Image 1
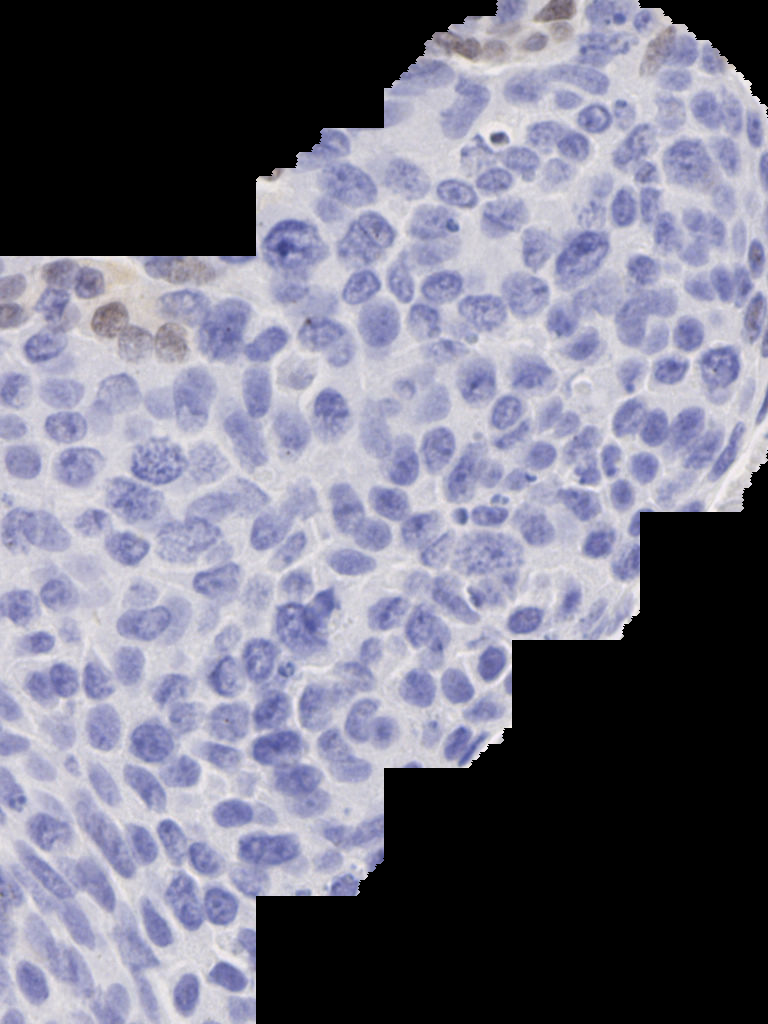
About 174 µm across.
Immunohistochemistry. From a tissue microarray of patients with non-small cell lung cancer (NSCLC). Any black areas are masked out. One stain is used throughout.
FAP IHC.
{"tissue": "tumor"}
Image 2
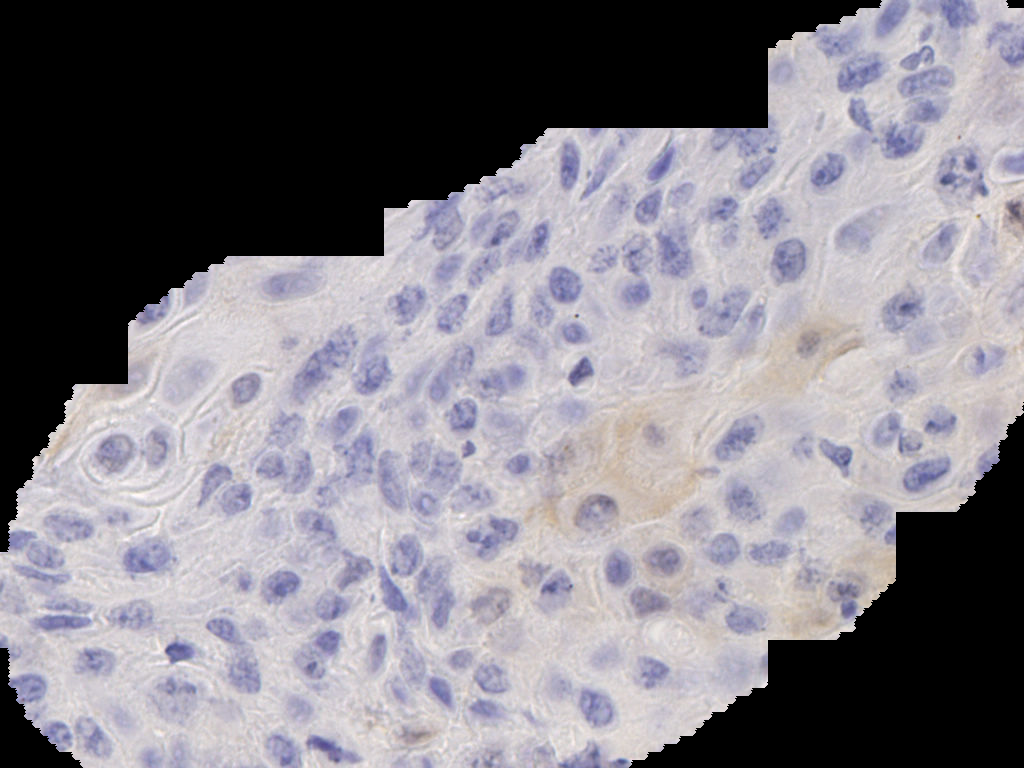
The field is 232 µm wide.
{"tissue": "tumor"}
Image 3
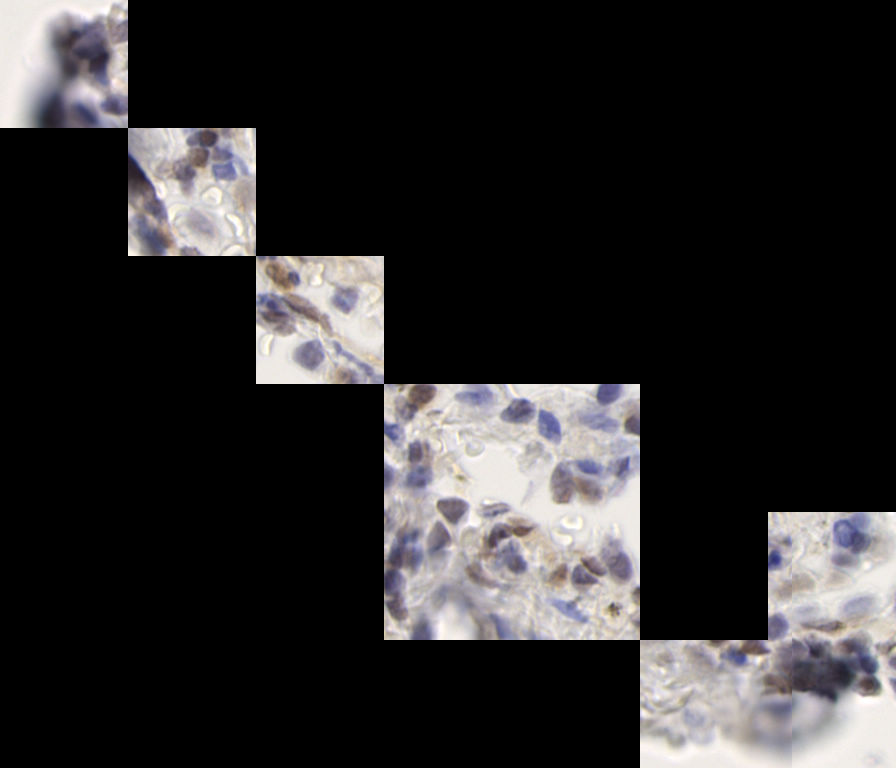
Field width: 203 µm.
{"tissue": "alveoli"}
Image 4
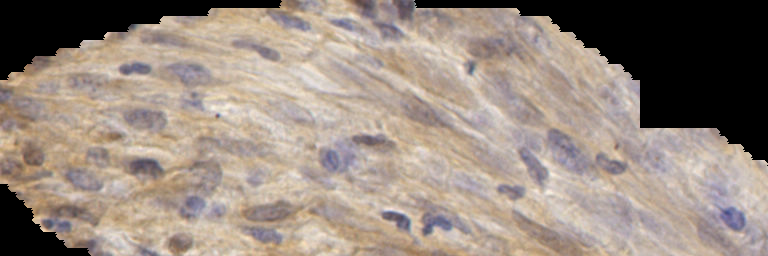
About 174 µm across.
{"tissue": "stroma"}